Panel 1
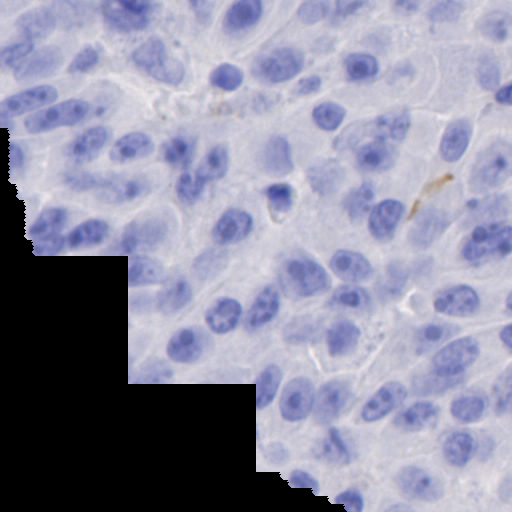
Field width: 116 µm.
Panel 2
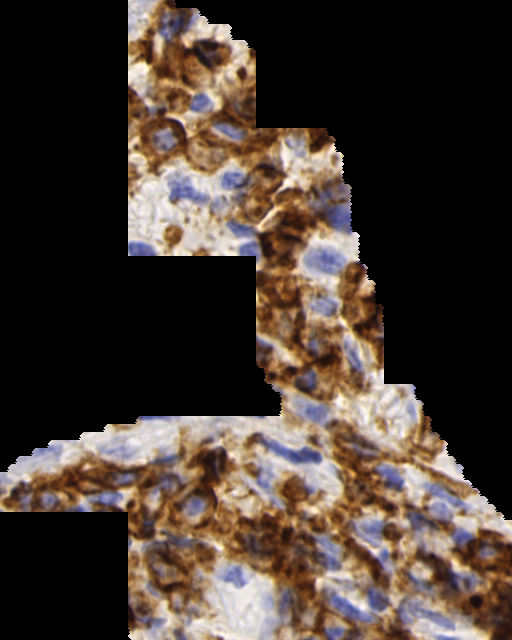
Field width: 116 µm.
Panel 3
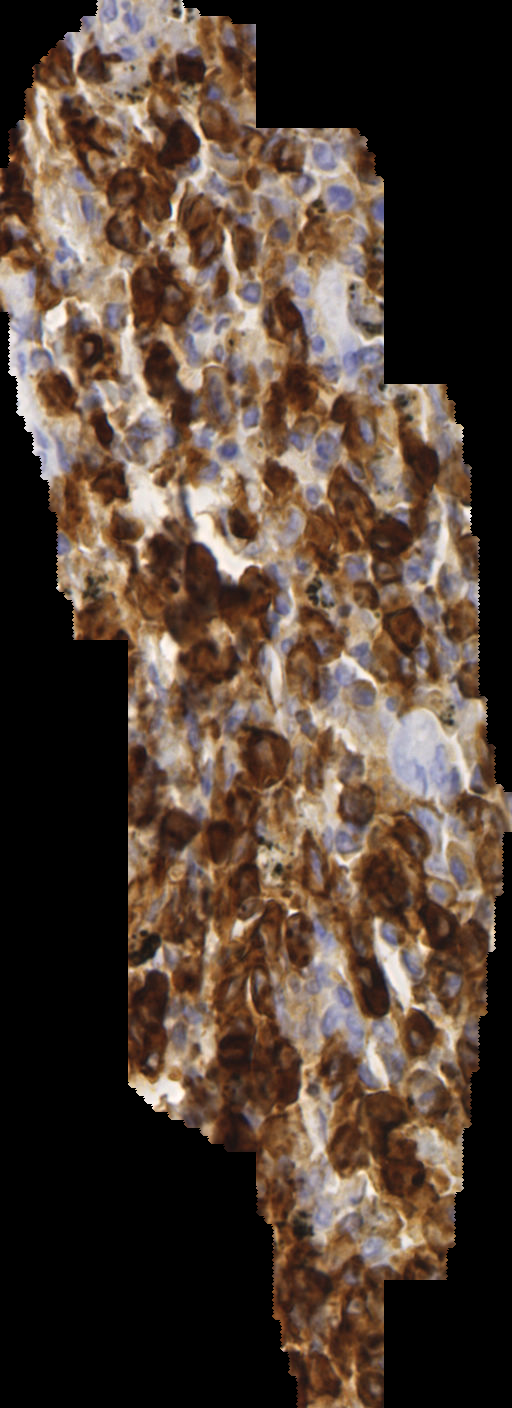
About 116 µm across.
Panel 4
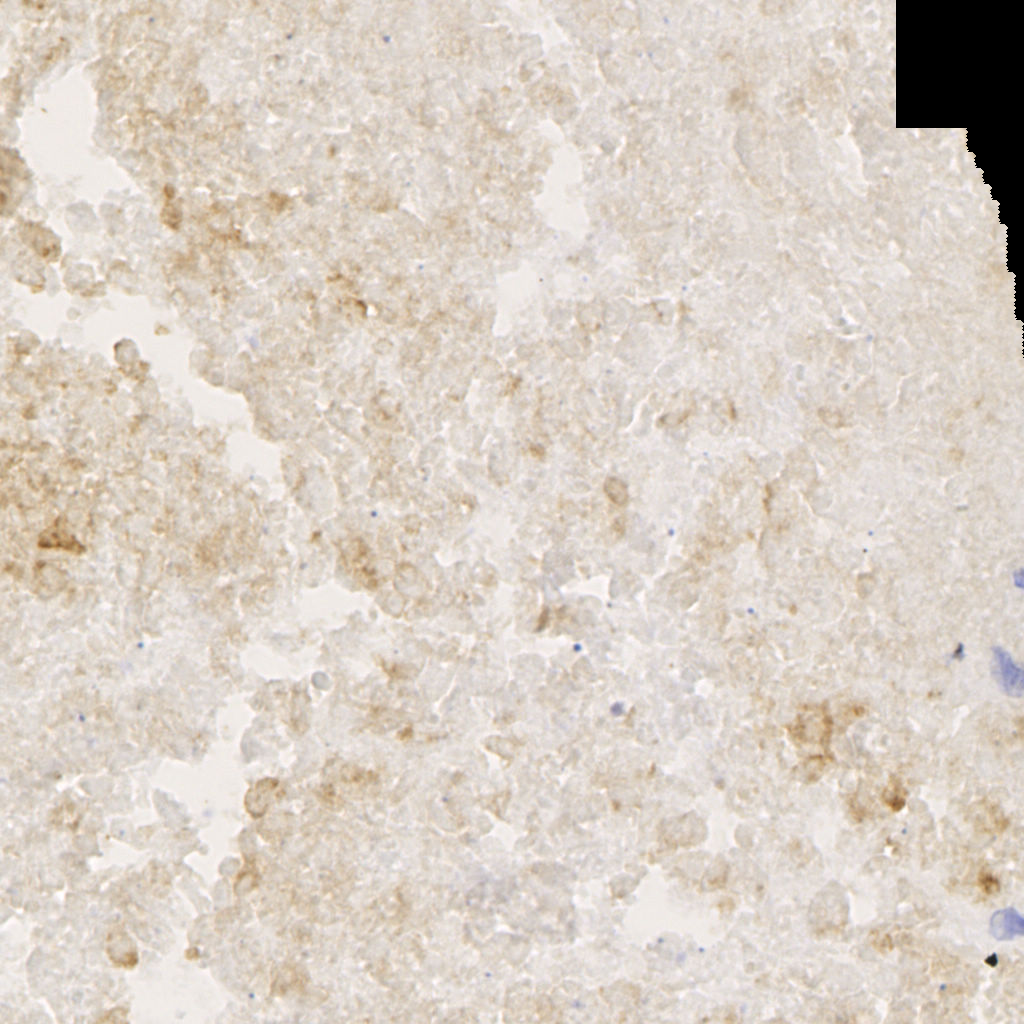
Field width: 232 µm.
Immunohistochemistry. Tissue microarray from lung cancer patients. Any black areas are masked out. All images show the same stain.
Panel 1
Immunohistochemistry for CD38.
Tissue type: tumor.
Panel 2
The field consists mainly of immune cells.
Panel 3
This field shows immune cells.
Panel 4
This field shows necrosis.